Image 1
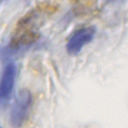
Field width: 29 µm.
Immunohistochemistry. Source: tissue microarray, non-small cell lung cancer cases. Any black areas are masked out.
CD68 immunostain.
The field consists mainly of alveoli.
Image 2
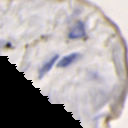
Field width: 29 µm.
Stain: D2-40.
This field shows alveoli.